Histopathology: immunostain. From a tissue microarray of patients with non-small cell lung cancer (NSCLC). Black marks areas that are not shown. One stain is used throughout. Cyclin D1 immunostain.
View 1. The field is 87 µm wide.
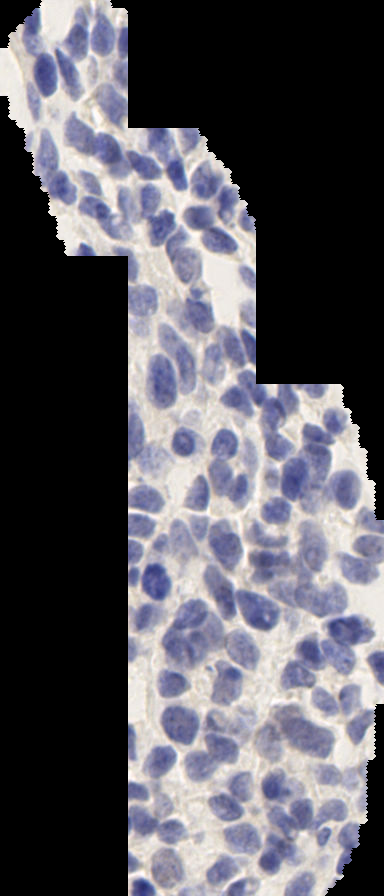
Tissue type: tumor cells.
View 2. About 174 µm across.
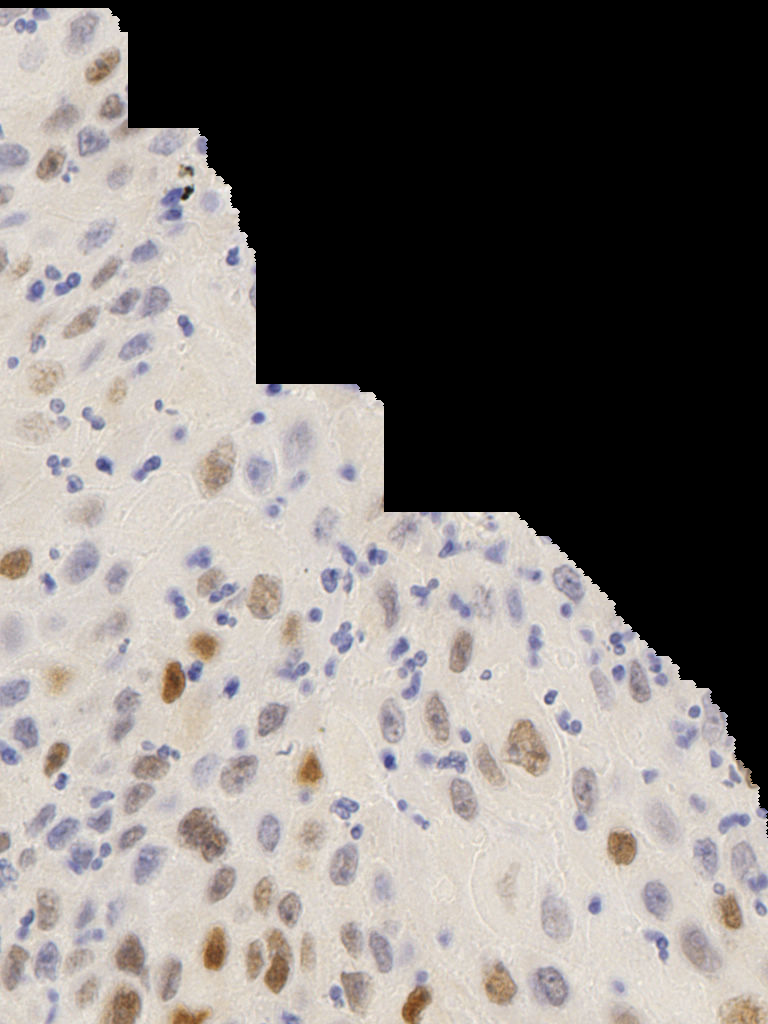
This field shows tumor cells.
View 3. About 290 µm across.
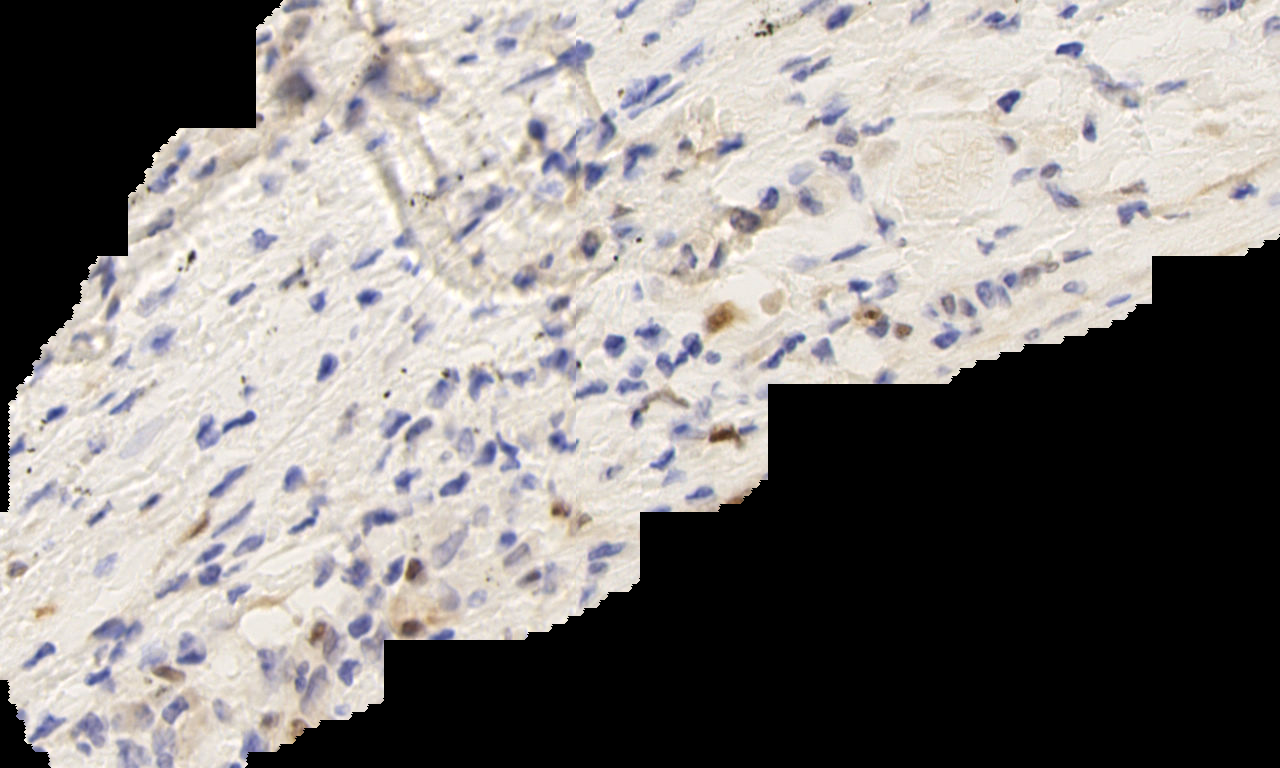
Stromal tissue.